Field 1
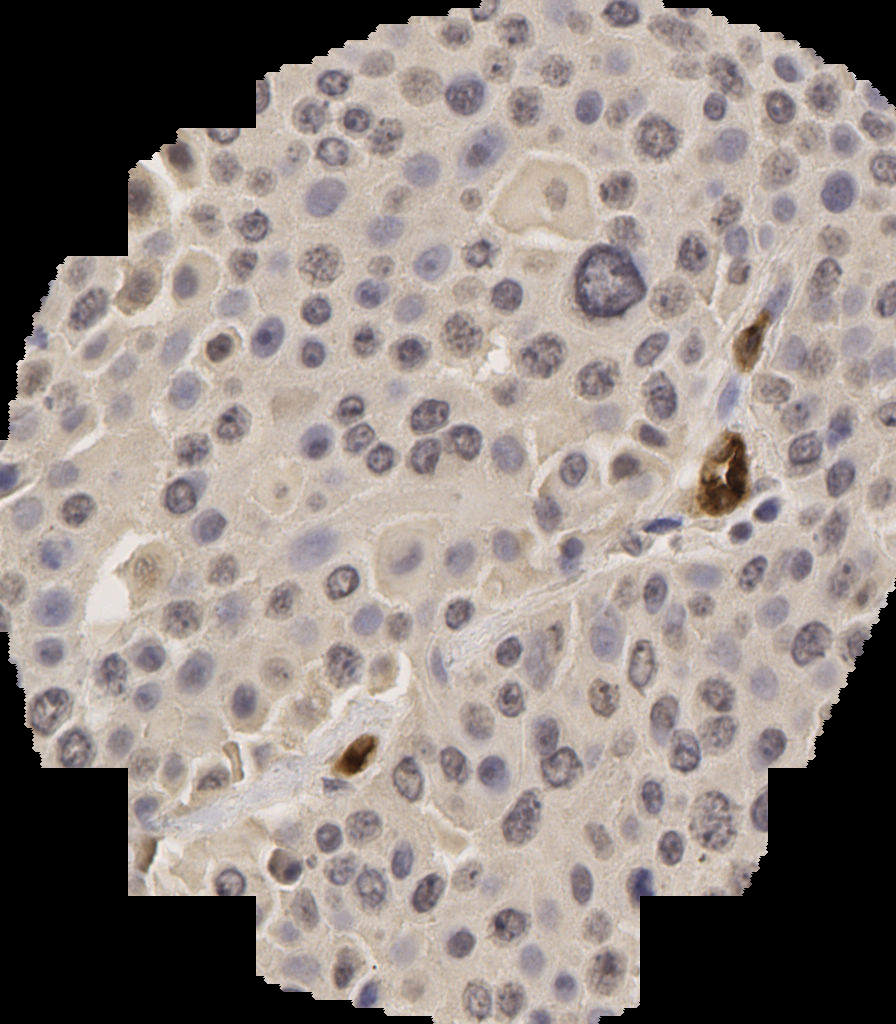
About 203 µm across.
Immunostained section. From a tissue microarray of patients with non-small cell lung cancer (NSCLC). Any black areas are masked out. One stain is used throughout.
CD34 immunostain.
Tissue type: tumor.
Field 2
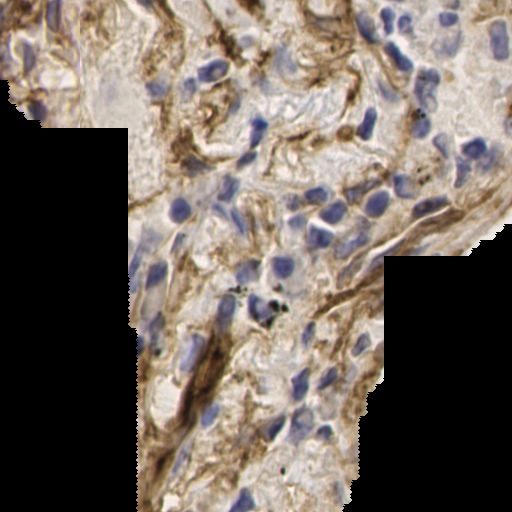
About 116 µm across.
Predominantly stromal tissue.